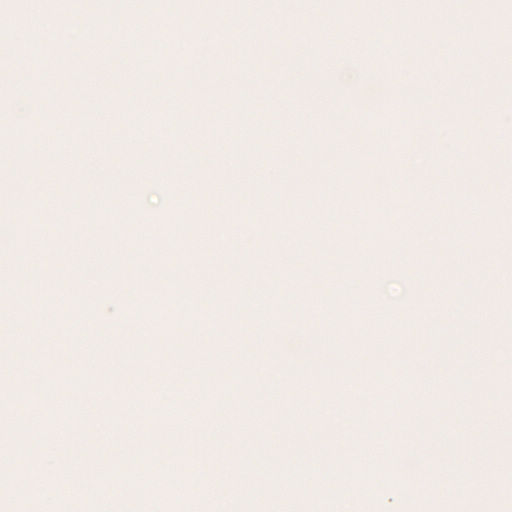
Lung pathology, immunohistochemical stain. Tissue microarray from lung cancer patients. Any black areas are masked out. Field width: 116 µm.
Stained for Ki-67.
Background.